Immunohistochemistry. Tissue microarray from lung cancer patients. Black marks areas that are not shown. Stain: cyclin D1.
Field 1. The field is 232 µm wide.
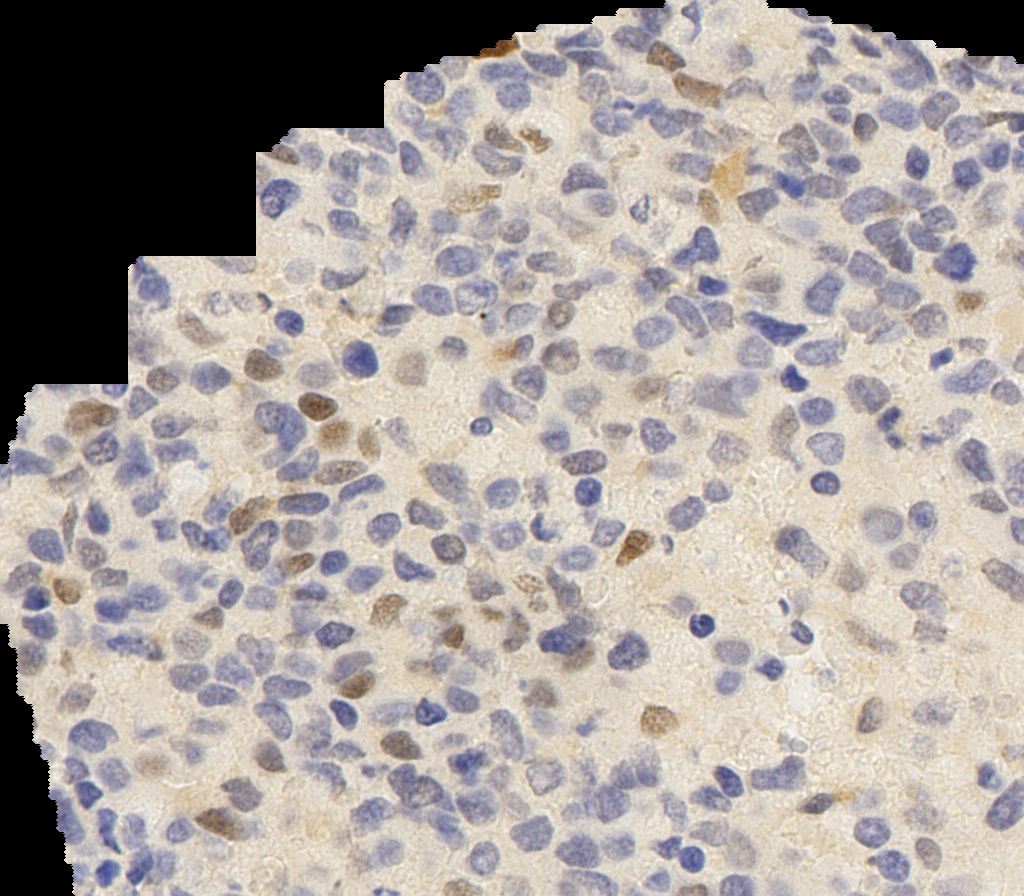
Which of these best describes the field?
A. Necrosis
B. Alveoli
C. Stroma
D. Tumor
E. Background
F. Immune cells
D. Tumor
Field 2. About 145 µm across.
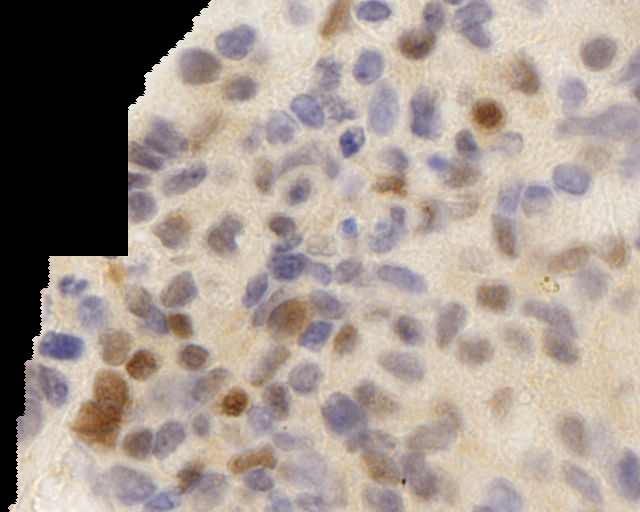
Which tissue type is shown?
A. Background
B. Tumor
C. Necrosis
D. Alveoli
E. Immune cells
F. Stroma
B. Tumor